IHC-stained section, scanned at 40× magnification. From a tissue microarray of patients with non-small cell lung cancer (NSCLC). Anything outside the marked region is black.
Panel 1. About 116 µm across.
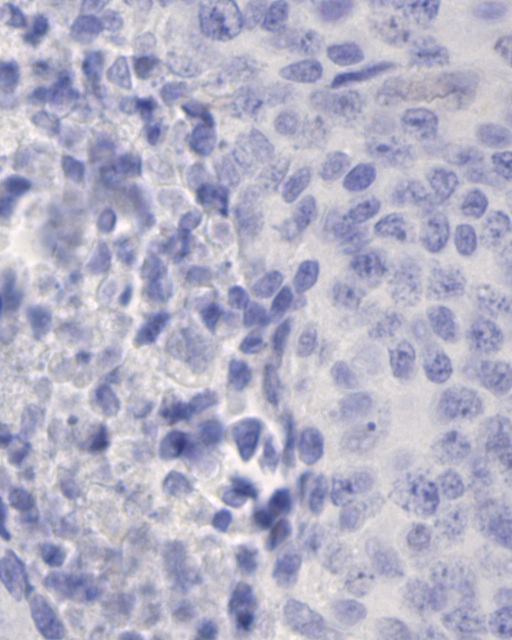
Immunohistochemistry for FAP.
Tumor cells.
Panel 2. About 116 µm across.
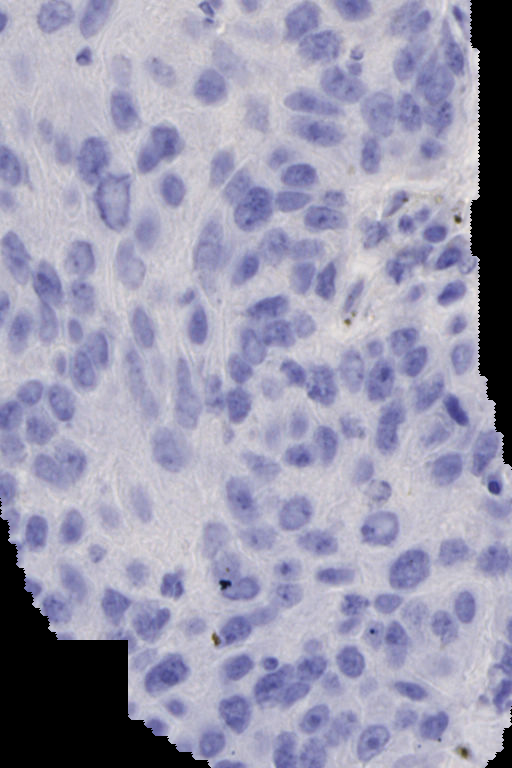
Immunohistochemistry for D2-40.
Tissue type: tumor cells.